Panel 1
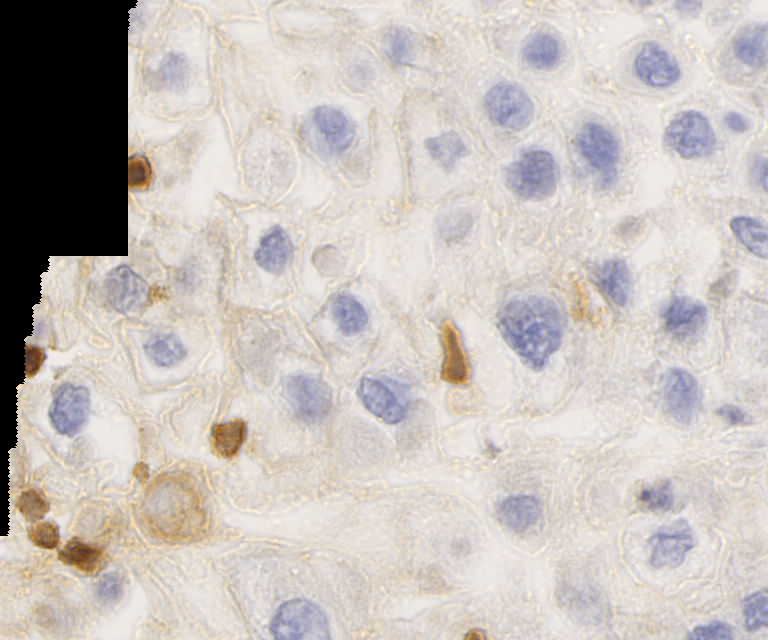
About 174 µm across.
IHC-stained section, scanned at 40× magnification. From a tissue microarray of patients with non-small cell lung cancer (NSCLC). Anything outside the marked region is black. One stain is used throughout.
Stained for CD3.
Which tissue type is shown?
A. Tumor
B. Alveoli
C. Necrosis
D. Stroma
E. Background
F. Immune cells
A. Tumor
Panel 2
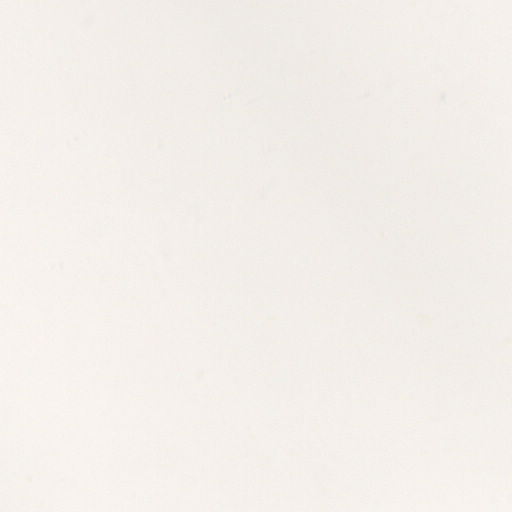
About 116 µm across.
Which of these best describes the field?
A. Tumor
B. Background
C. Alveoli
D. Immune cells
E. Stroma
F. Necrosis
B. Background